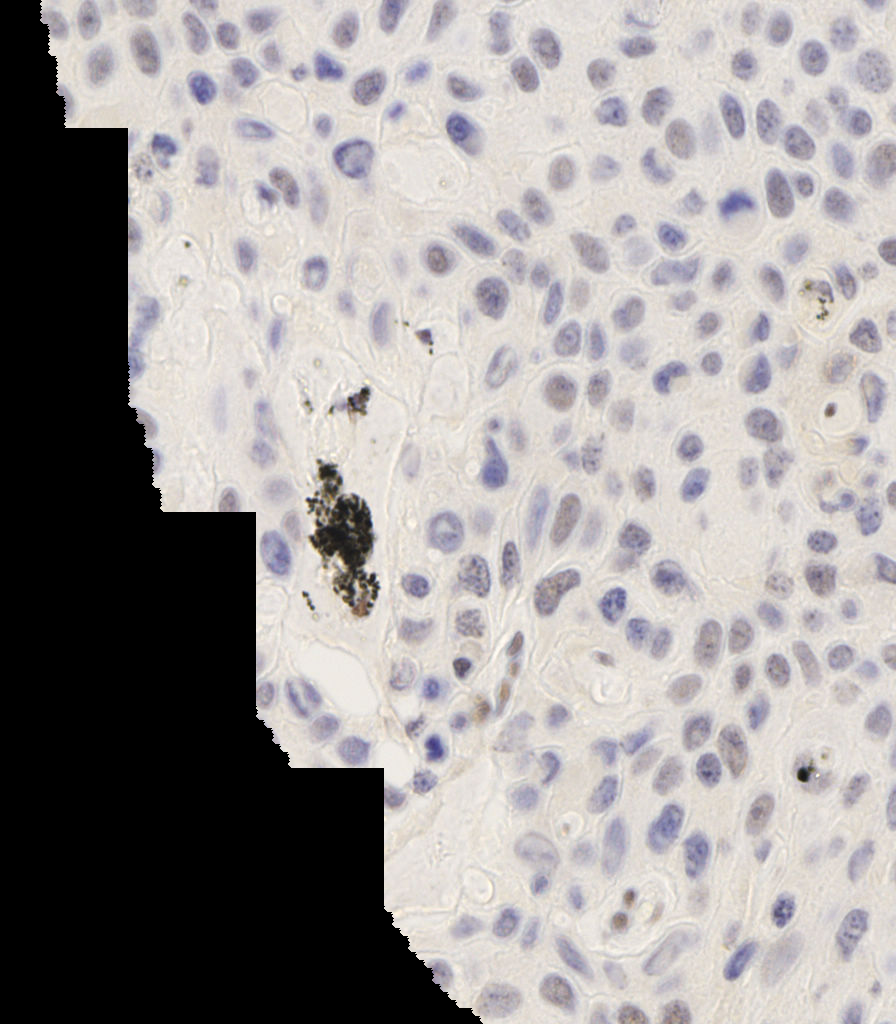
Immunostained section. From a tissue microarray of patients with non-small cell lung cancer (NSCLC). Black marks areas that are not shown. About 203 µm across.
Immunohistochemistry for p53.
Predominantly tumor.